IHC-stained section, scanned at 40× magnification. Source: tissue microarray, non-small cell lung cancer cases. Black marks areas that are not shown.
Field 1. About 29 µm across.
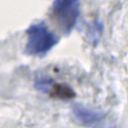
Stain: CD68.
This field shows alveolar tissue.
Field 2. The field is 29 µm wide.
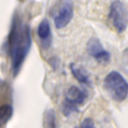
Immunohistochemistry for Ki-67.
Predominantly alveolar tissue.
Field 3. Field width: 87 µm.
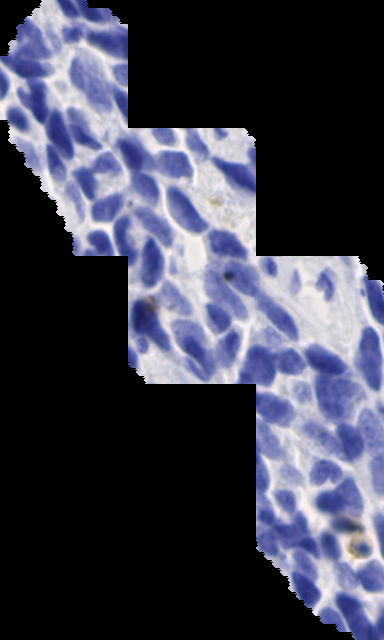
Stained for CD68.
This field shows tumor tissue.